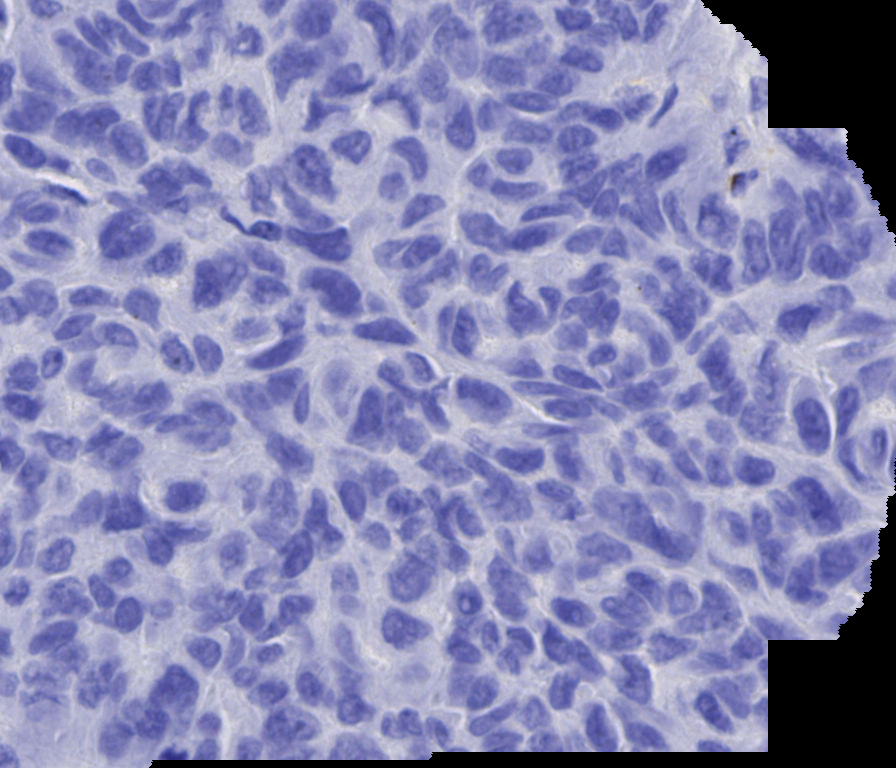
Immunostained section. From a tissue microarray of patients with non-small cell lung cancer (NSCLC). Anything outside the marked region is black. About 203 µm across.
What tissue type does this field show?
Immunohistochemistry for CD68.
Tumor cells.